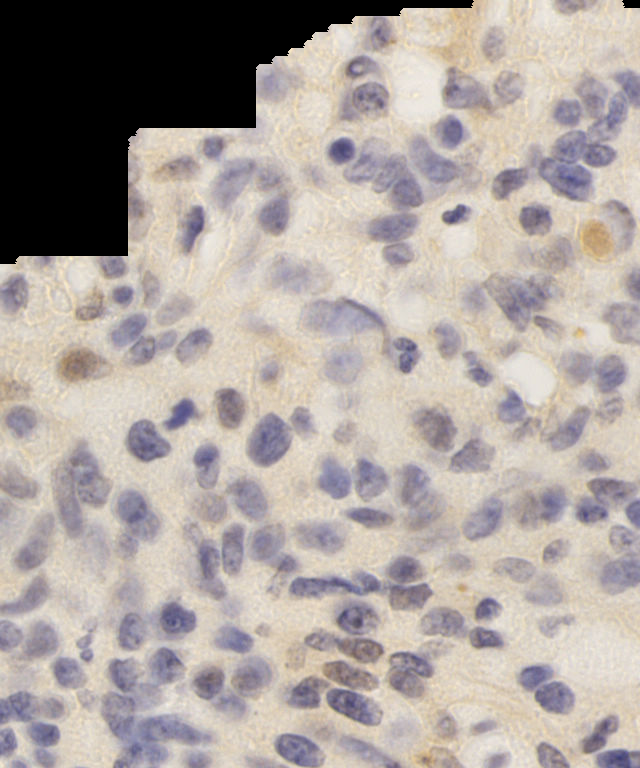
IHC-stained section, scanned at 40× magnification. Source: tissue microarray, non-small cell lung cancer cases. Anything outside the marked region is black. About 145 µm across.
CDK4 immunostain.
{"tissue": "tumor"}